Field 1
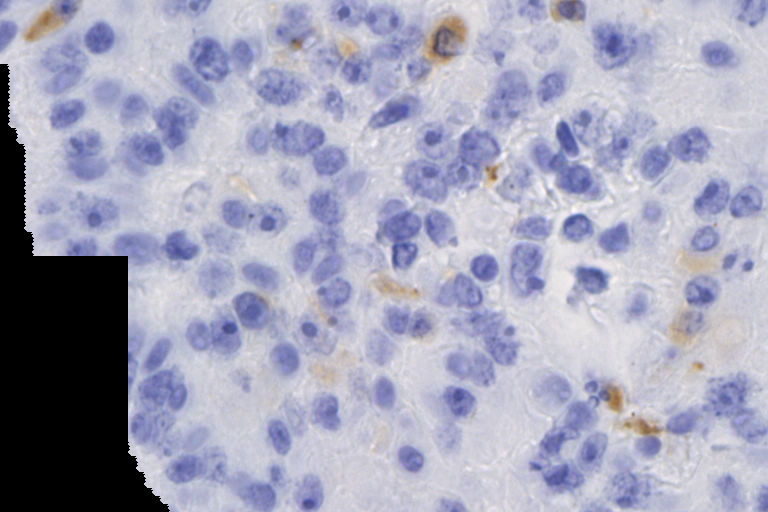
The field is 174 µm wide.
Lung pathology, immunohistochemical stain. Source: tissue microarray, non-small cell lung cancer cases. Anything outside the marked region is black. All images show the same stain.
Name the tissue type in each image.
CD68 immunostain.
Tumor.
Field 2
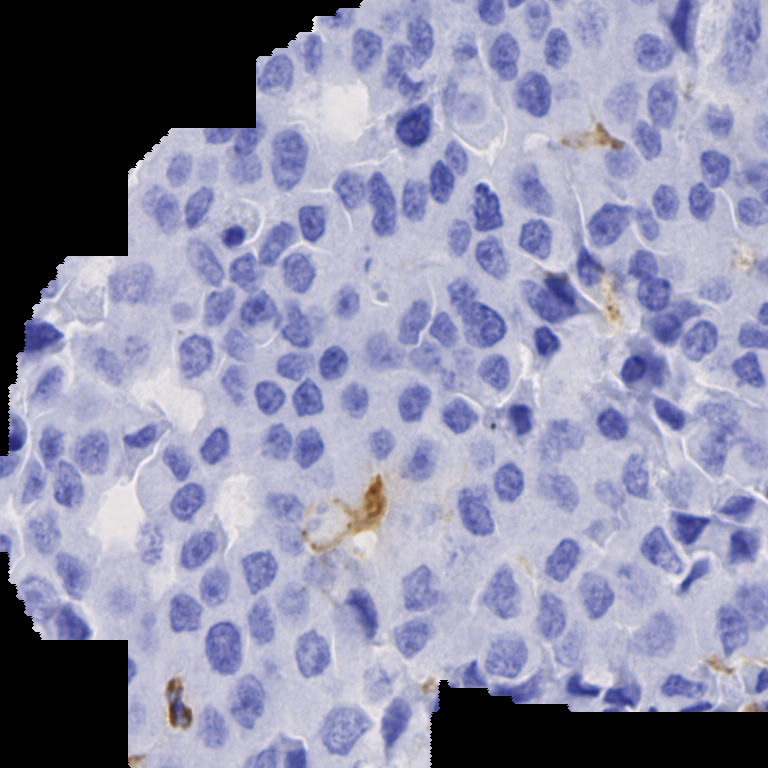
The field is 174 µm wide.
Tumor.